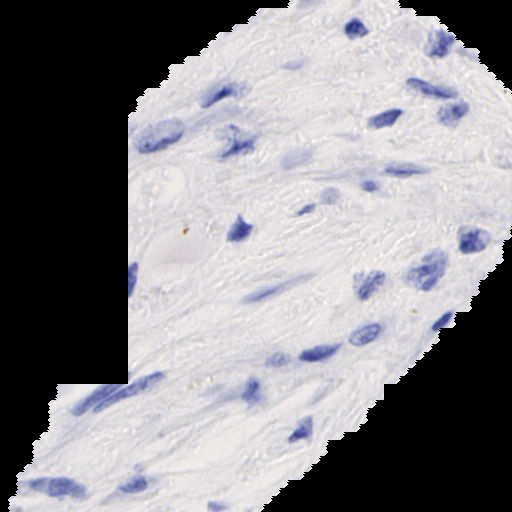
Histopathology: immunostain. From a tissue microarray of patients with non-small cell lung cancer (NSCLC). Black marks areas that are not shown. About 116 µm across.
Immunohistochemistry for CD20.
Predominantly stromal tissue.